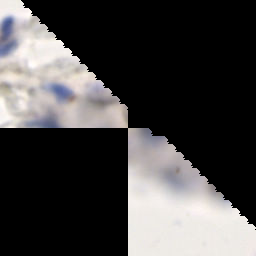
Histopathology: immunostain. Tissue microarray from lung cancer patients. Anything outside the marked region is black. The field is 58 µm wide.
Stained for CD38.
Alveoli.